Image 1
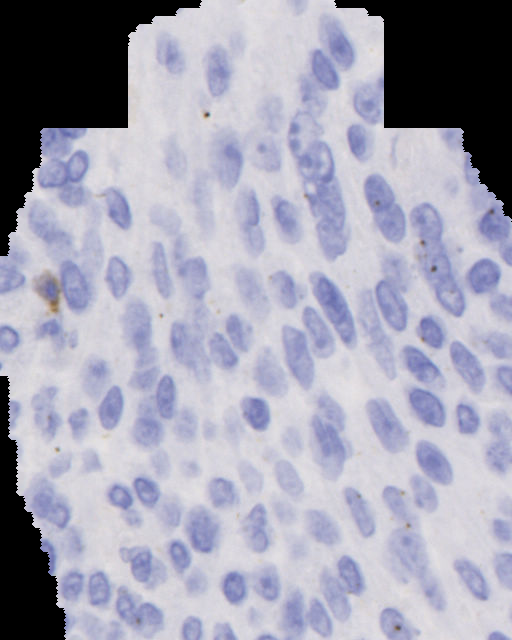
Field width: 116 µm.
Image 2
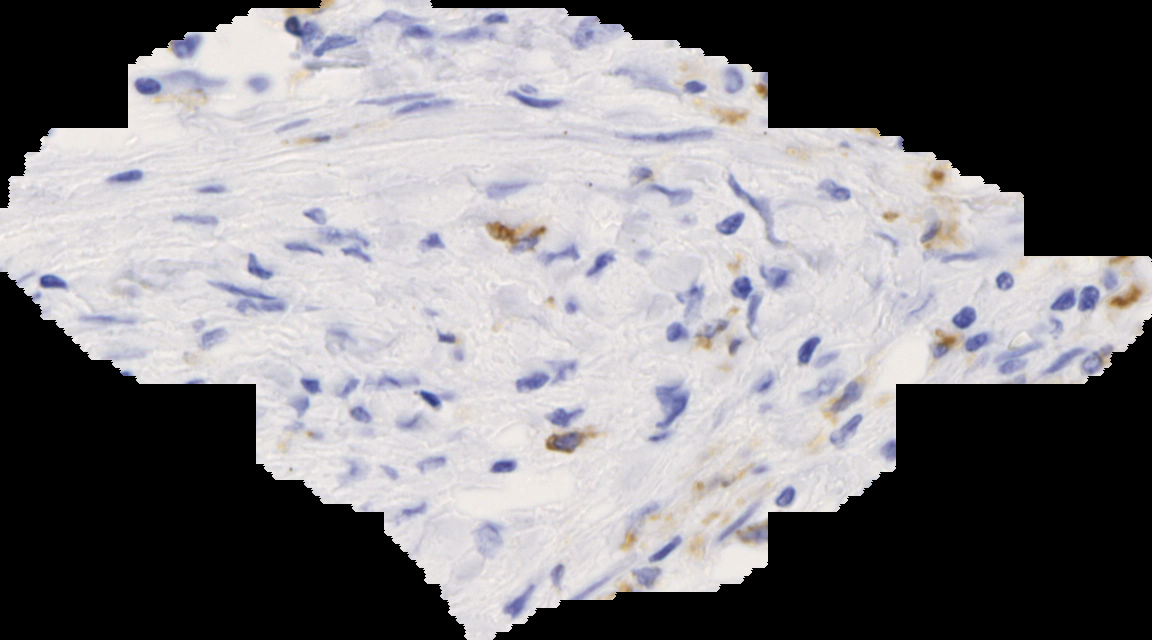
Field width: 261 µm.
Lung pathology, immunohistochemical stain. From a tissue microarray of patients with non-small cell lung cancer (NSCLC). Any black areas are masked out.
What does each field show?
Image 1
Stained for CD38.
Tumor cells.
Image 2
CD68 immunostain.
Stroma.